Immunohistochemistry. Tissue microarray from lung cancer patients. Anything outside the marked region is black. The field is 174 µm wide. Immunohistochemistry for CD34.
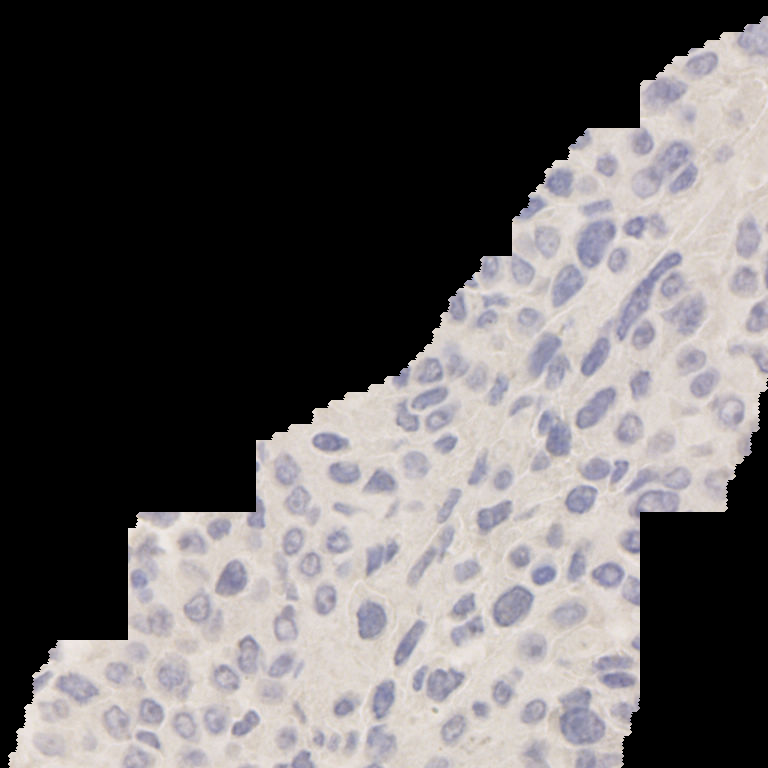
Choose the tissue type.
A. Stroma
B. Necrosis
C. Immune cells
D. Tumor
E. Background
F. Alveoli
D. Tumor